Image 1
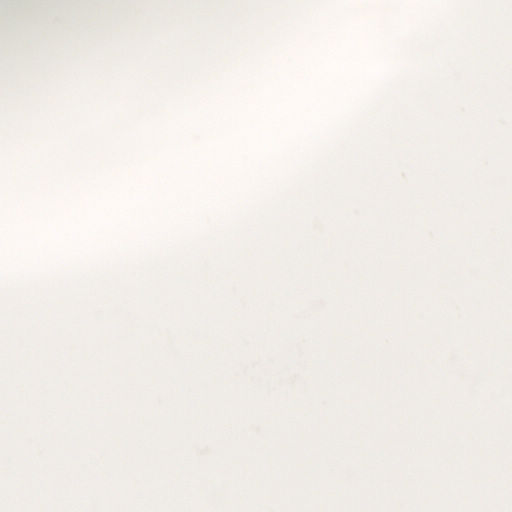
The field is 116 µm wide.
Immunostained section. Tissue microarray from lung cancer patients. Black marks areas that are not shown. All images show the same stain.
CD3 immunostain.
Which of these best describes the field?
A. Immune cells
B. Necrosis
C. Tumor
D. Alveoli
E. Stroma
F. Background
F. Background
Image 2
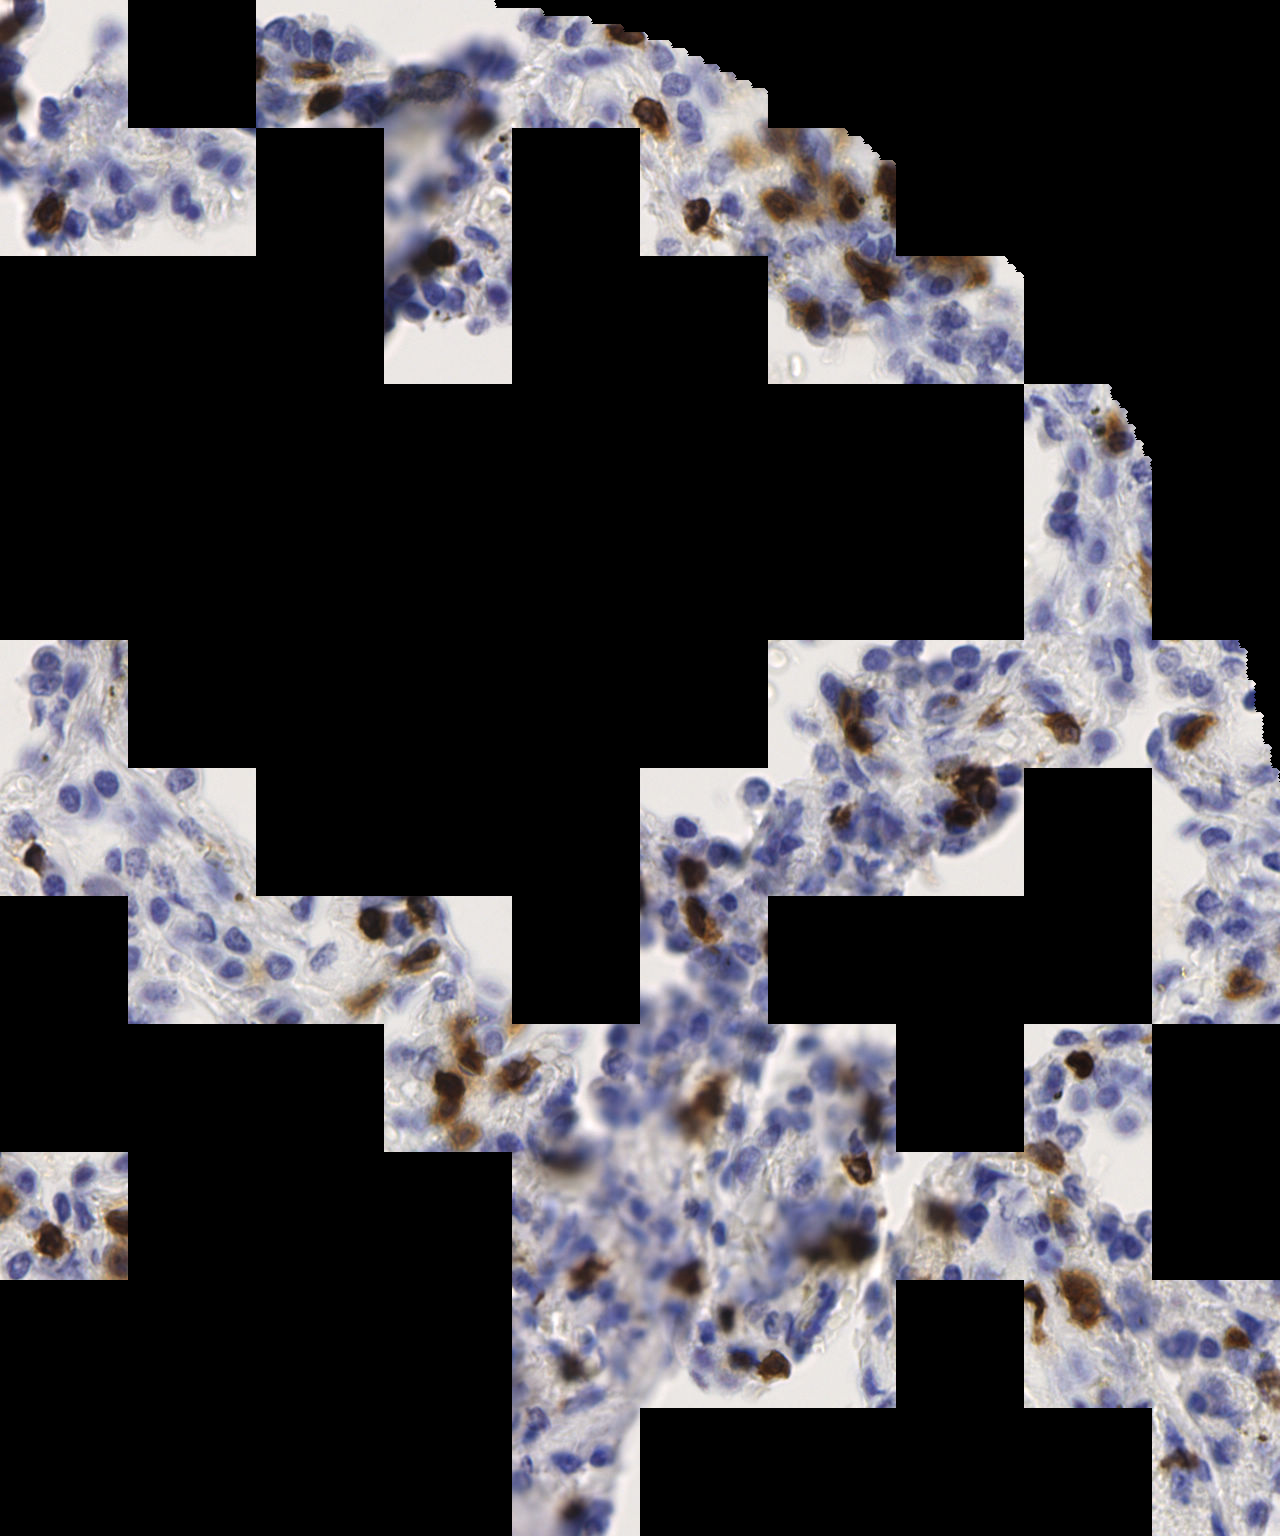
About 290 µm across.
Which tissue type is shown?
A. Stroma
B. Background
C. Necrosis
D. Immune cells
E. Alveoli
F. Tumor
E. Alveoli